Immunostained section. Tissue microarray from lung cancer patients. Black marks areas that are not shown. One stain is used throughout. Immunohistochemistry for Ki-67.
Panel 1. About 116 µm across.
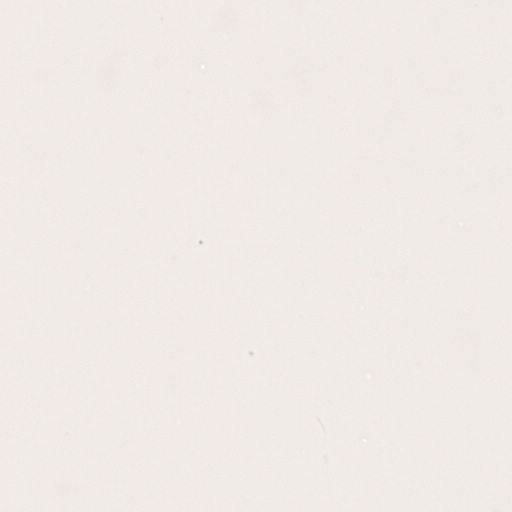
Tissue: background
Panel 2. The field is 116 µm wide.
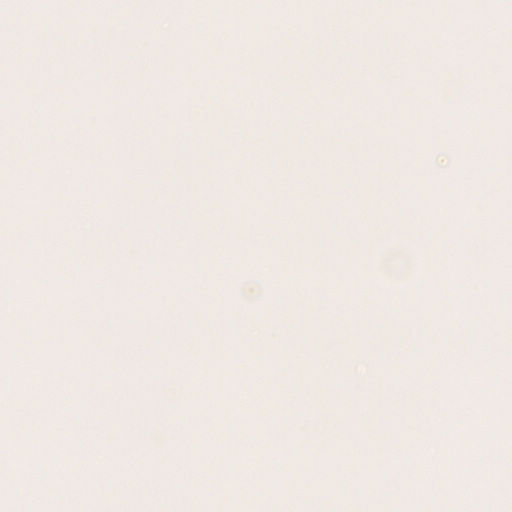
Tissue: background